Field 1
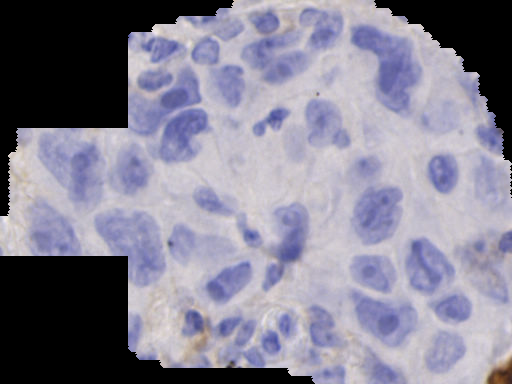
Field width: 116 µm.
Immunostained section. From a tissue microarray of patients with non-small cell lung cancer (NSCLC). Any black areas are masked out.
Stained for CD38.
{"tissue": "tumor"}
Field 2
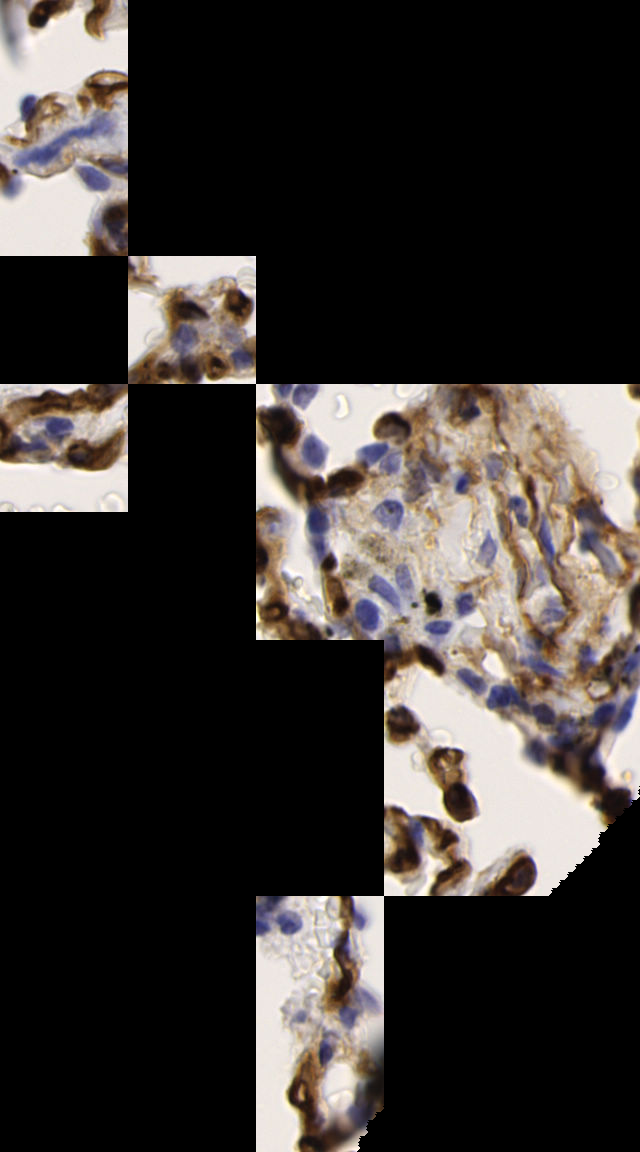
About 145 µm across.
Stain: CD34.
{"tissue": "alveoli"}
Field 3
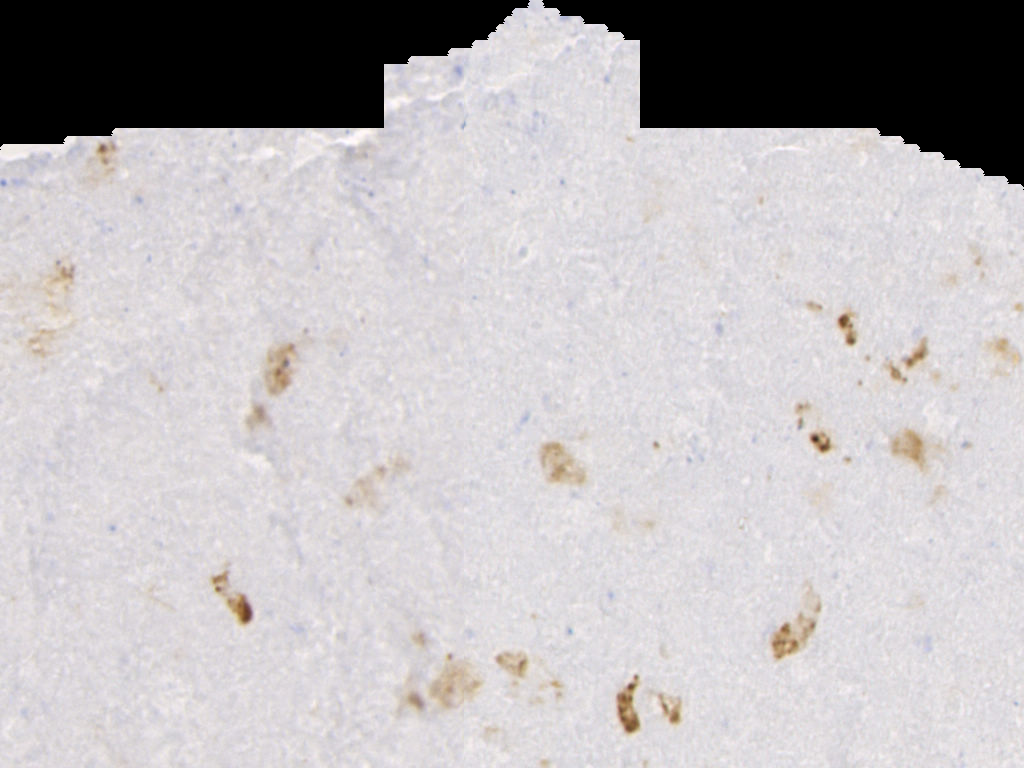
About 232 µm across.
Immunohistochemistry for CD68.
{"tissue": "necrosis"}
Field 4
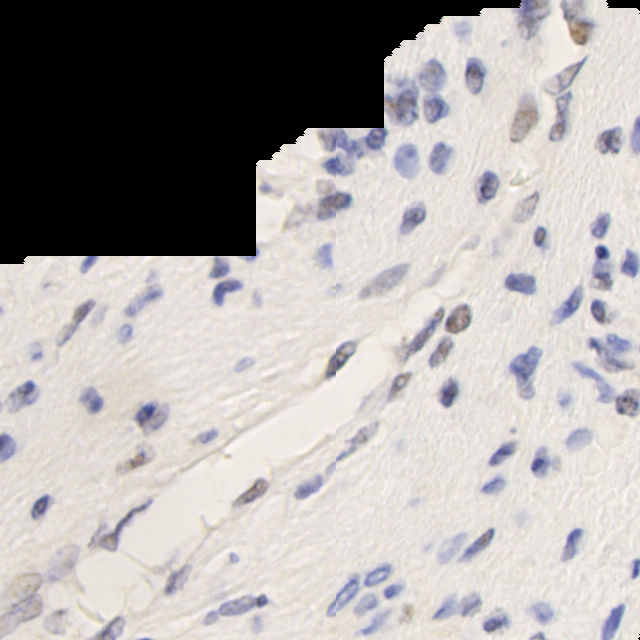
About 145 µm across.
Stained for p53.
{"tissue": "stroma"}